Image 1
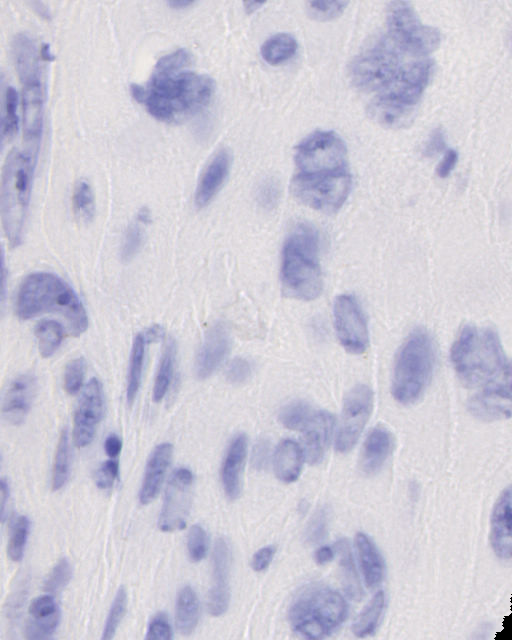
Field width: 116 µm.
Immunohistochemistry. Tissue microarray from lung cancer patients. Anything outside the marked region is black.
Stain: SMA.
The region was marked as tumor.
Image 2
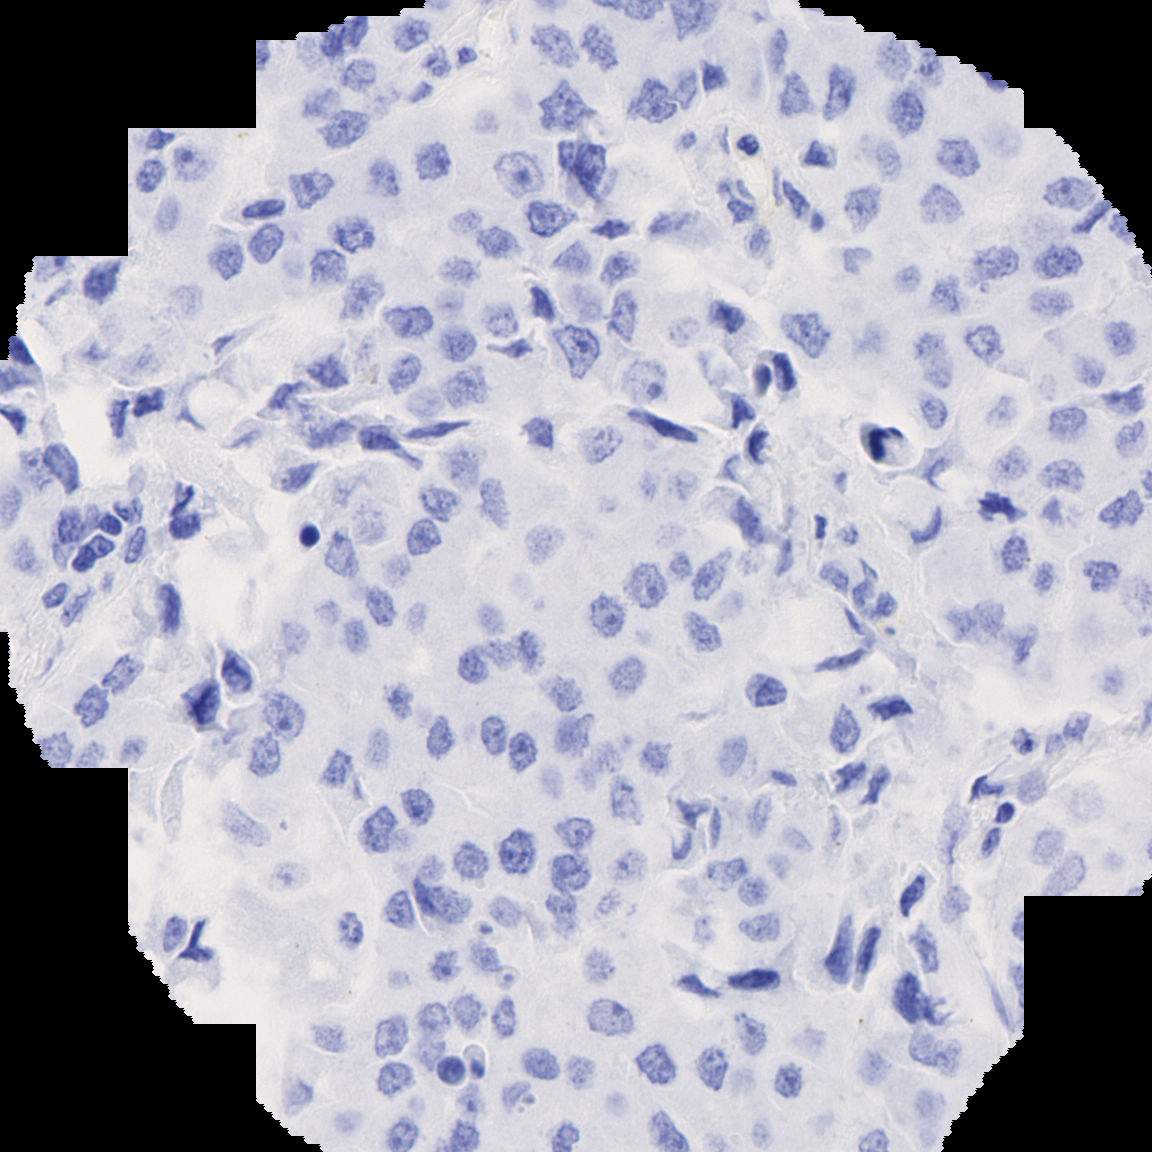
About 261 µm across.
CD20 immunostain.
This field shows tumor.
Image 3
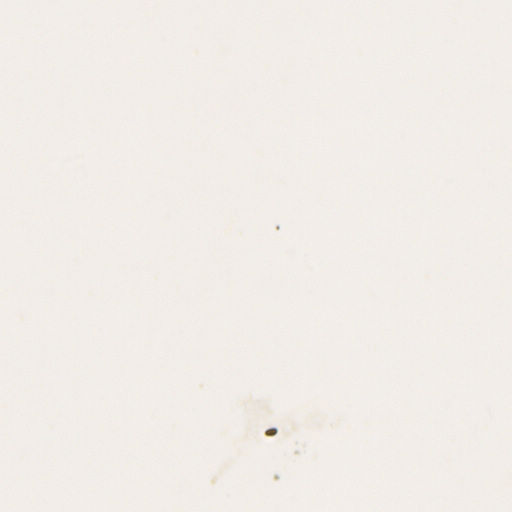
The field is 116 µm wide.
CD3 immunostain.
Background.
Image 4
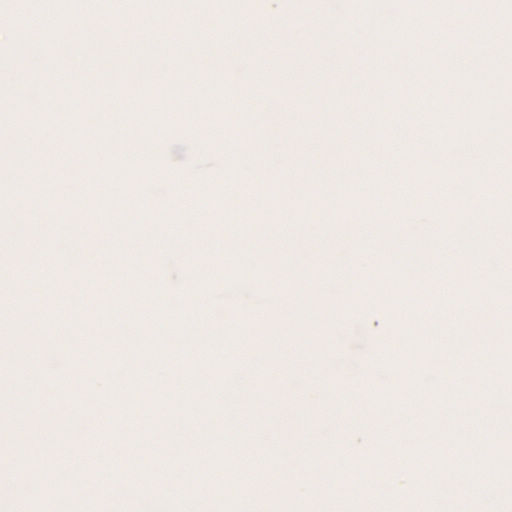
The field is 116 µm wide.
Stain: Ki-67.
Labeled "background".
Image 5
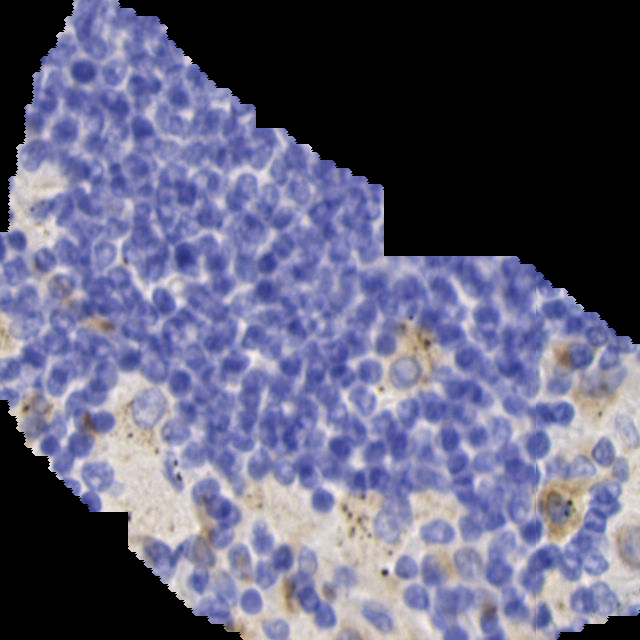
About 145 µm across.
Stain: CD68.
Predominantly immune cells.